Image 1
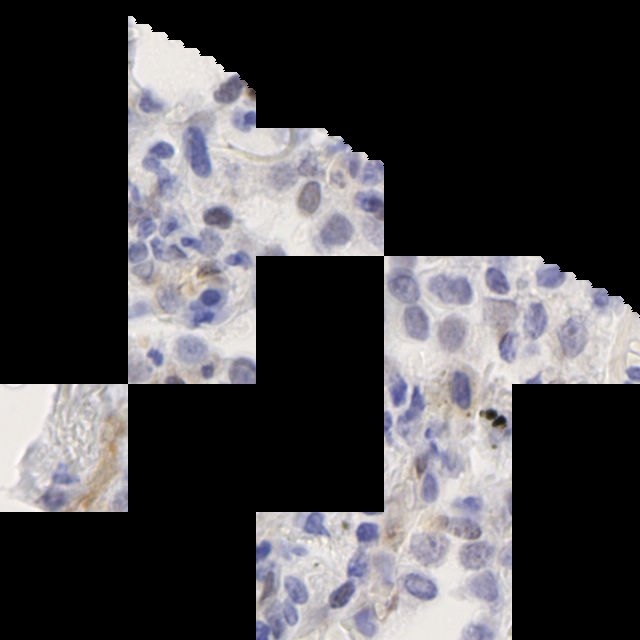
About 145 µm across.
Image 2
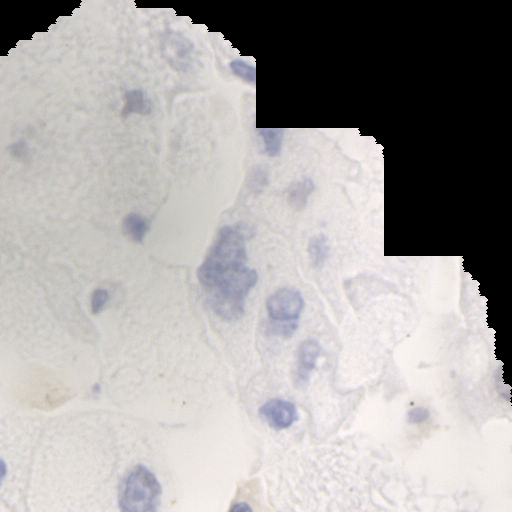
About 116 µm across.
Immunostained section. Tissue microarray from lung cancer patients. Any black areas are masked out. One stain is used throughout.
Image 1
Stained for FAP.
The field consists mainly of alveolar tissue.
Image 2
The field consists mainly of tumor tissue.